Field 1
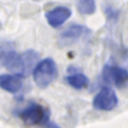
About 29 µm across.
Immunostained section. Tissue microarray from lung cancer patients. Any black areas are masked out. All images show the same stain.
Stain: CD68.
This field shows alveolar tissue.
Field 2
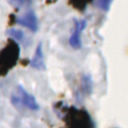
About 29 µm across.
The field consists mainly of alveolar tissue.
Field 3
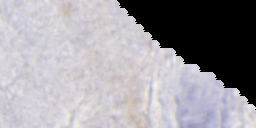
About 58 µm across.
The field consists mainly of necrotic tissue.
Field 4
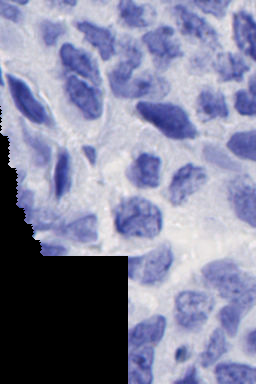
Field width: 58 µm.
Tumor cells.